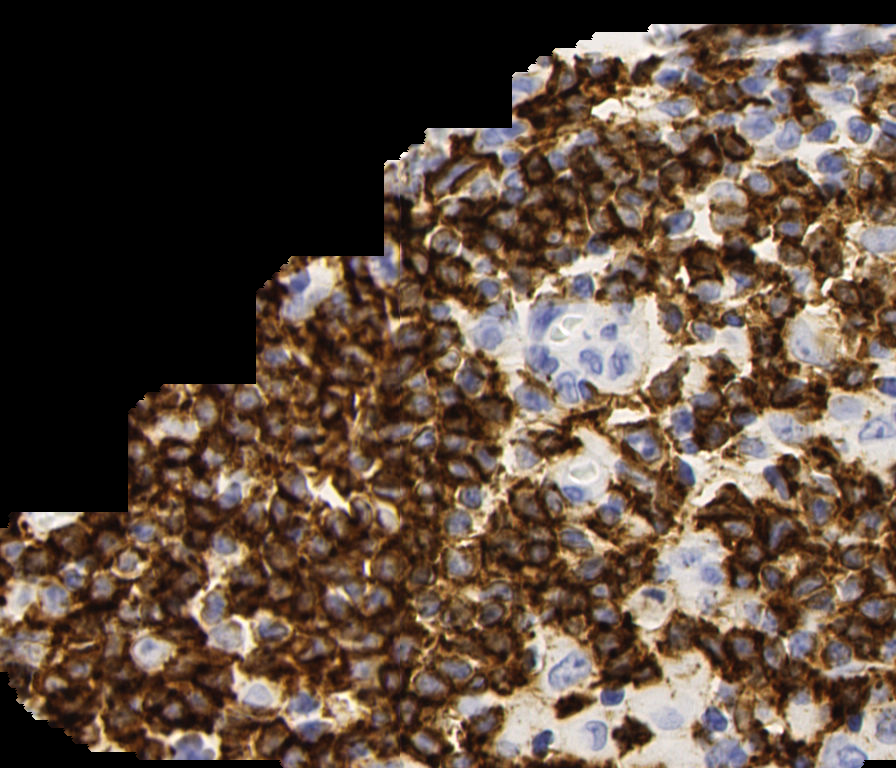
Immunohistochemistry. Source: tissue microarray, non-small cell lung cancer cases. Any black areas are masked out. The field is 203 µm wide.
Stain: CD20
Tissue: immune cells